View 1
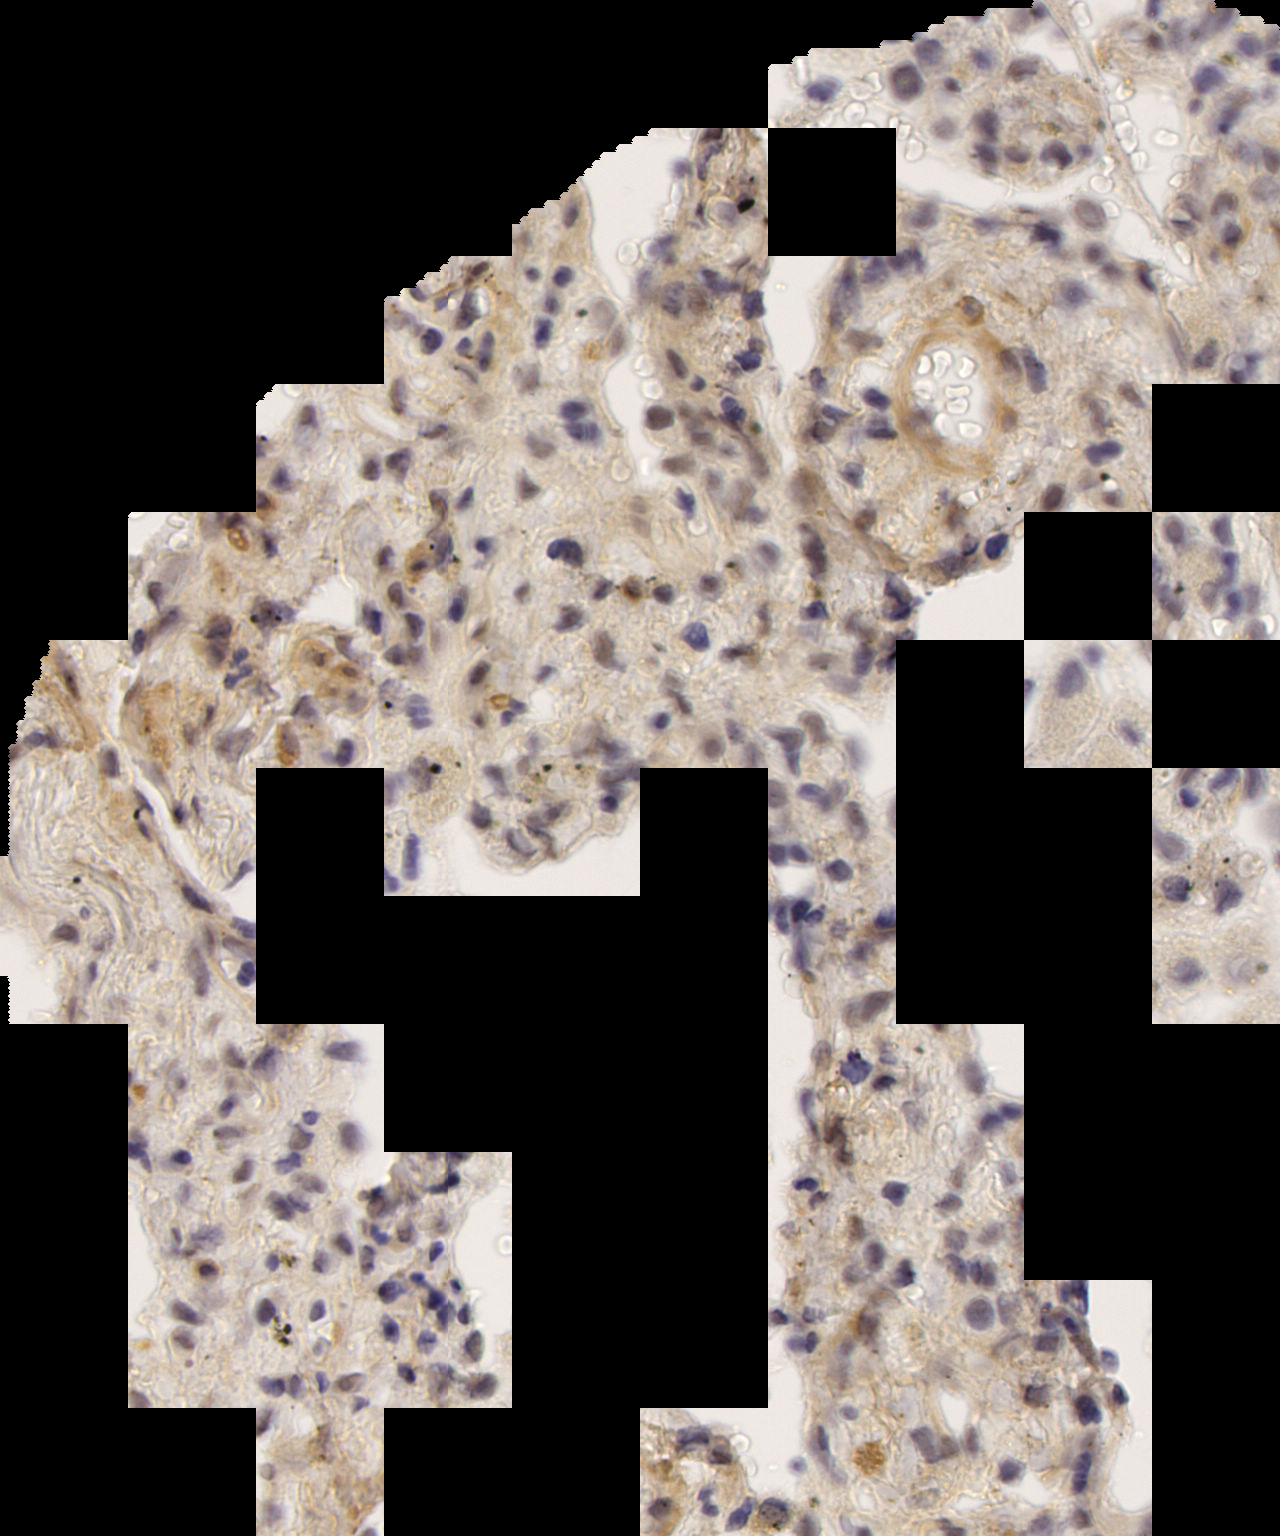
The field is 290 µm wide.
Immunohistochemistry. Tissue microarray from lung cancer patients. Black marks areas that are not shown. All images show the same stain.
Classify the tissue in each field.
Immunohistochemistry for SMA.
Alveoli.
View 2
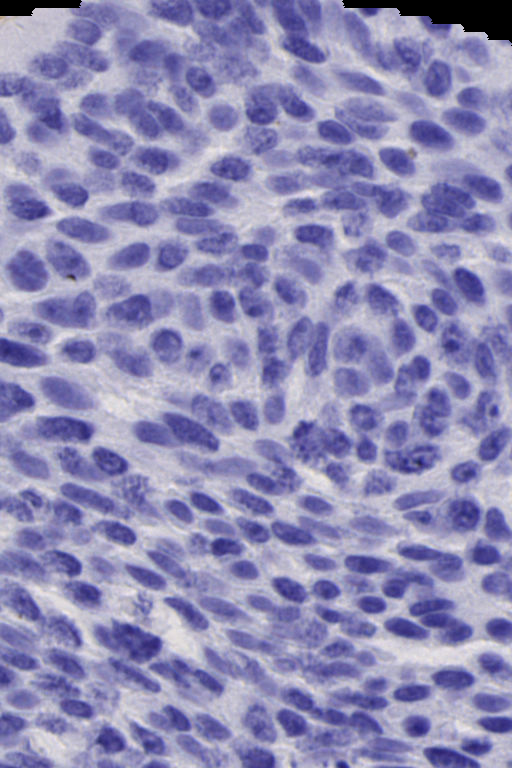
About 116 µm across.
Tumor cells.
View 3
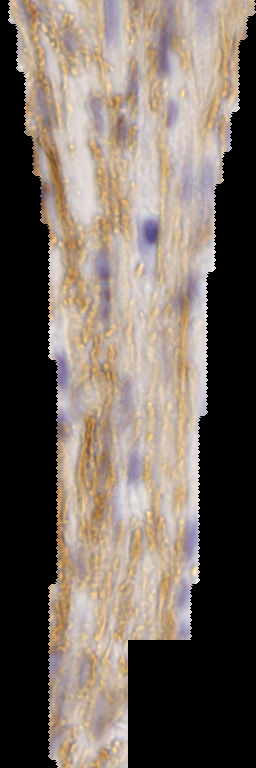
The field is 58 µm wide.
Stroma.